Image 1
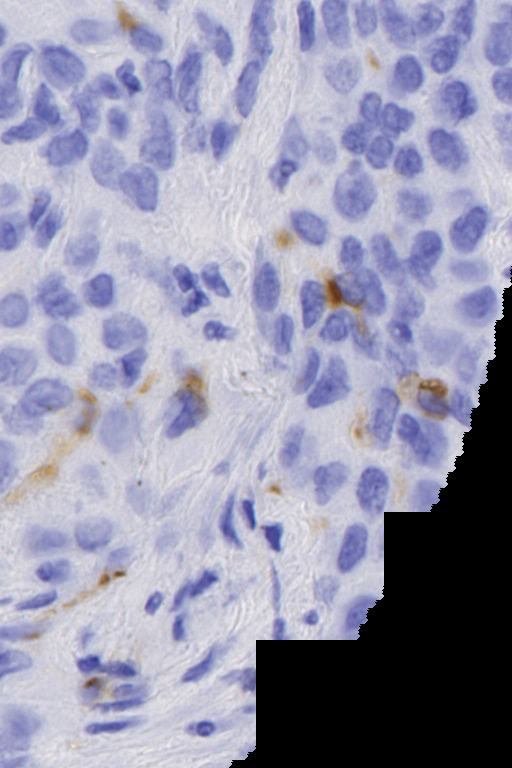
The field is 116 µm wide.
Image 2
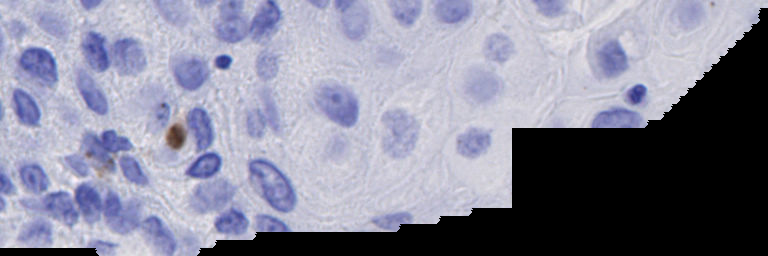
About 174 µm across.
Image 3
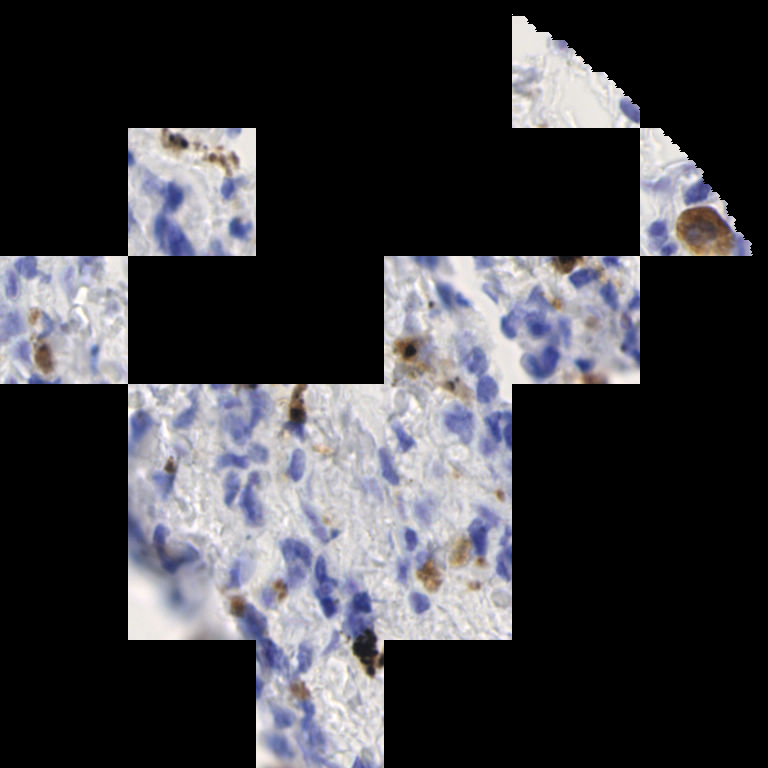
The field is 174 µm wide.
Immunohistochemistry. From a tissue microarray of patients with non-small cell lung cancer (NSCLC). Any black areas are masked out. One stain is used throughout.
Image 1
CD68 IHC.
The region was marked as tumor.
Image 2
The field consists mainly of tumor.
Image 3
The field consists mainly of alveoli.